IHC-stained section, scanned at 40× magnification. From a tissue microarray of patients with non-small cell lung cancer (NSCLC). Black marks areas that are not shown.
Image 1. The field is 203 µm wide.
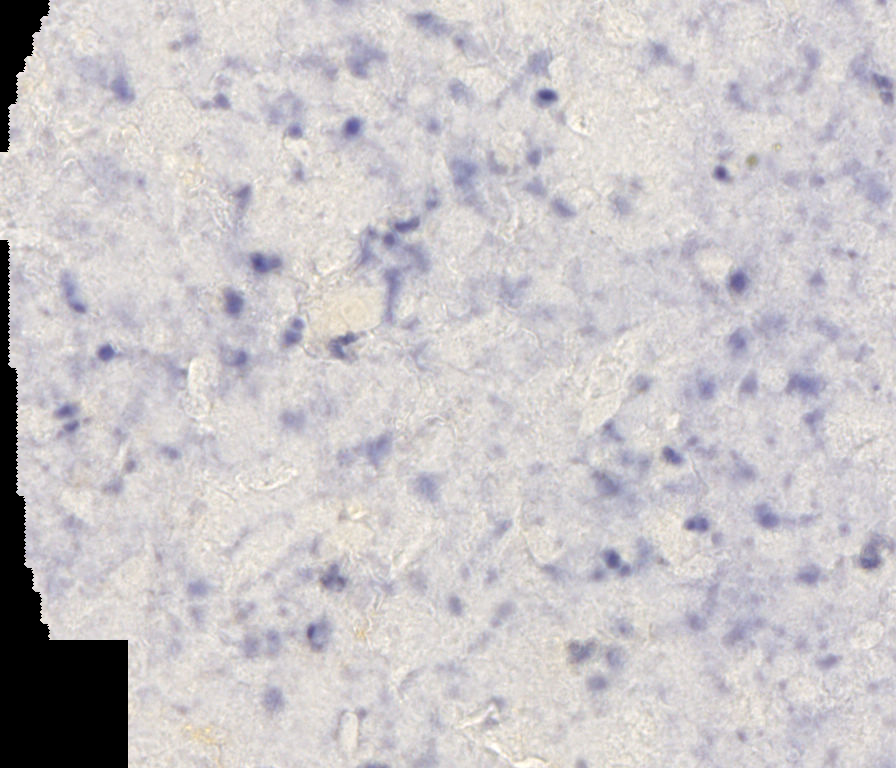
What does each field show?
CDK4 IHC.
Necrotic tissue.
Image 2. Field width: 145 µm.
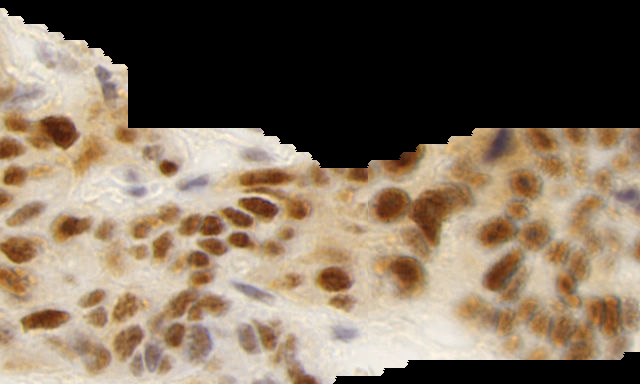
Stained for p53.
Tumor.